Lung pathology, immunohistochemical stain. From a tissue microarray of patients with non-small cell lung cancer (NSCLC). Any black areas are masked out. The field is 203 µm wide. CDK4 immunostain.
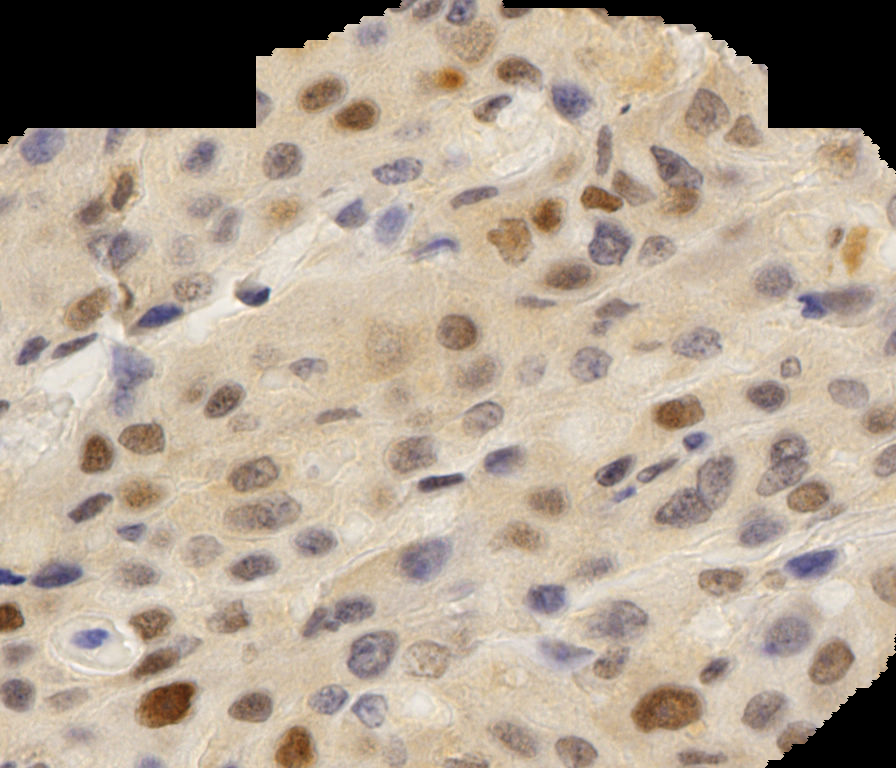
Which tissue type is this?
Tumor cells.